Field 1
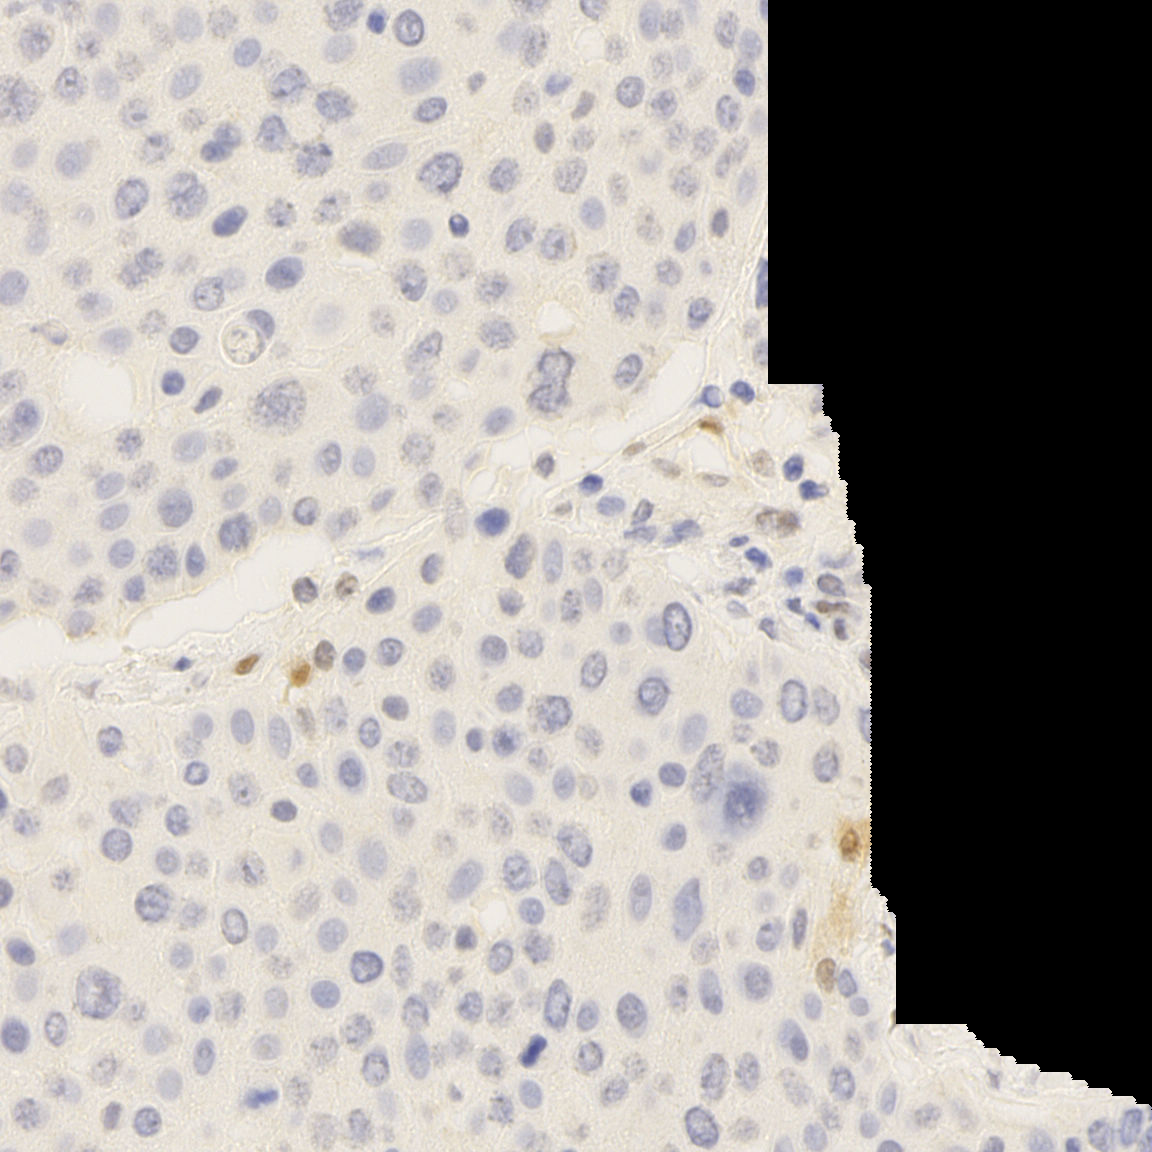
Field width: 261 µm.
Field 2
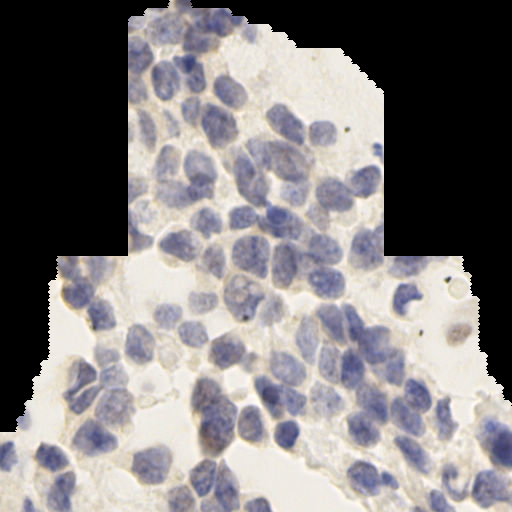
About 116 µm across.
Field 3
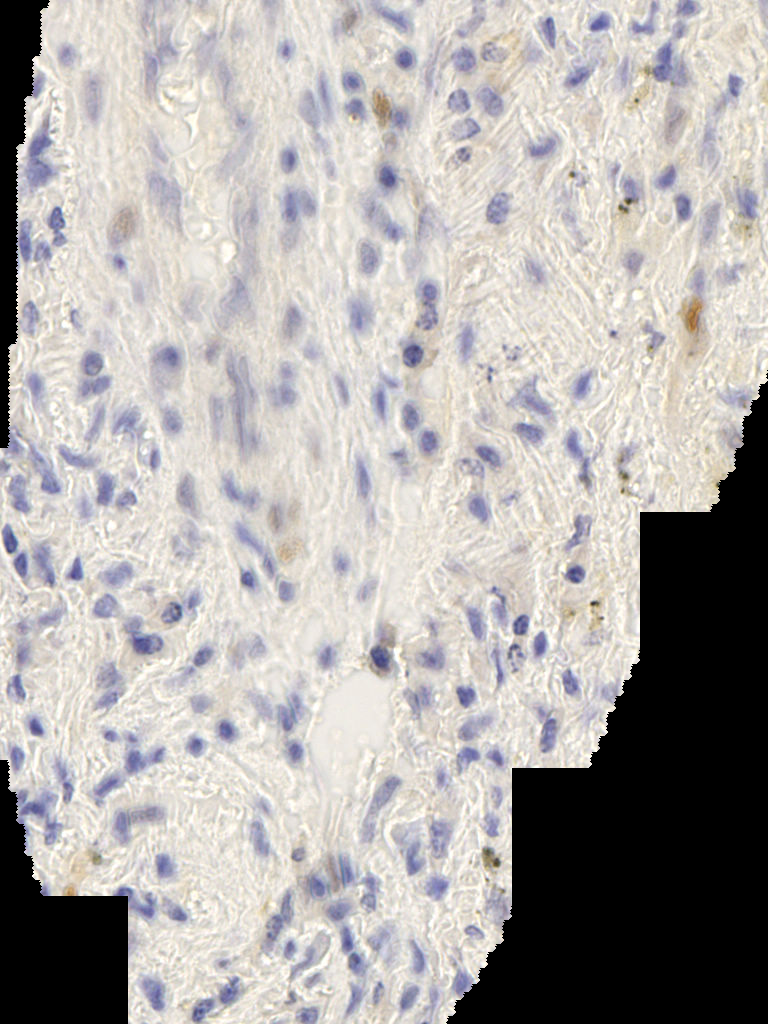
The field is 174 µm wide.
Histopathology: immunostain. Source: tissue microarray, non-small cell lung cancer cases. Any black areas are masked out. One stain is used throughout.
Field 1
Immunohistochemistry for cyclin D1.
Predominantly tumor.
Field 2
The field consists mainly of tumor.
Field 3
The field consists mainly of stromal tissue.